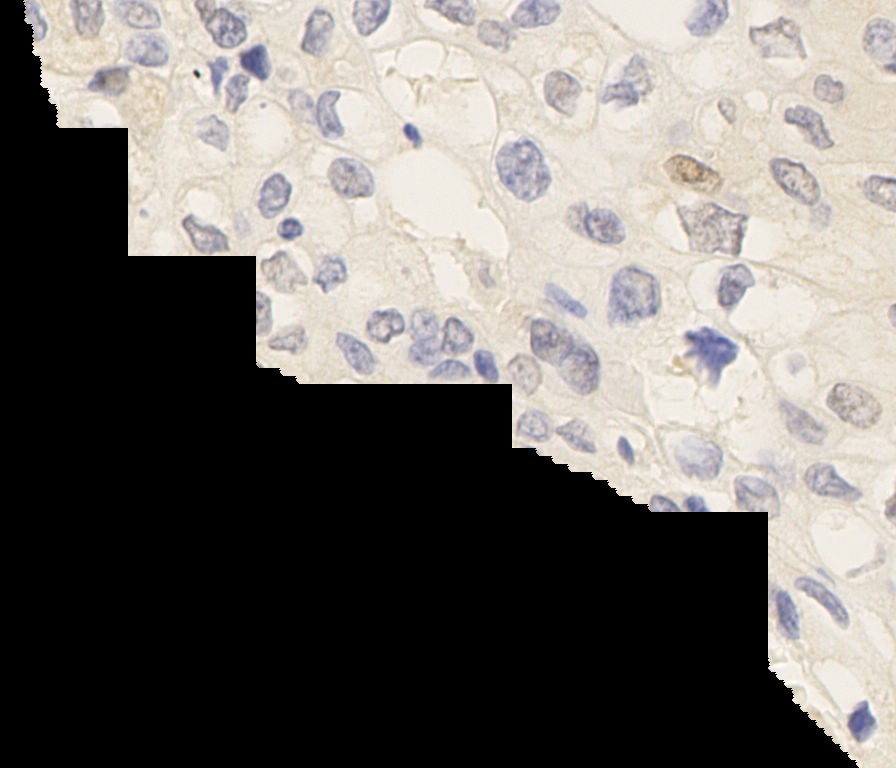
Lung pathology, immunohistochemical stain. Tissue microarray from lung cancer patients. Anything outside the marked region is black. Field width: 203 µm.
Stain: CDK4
Tissue: tumor